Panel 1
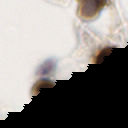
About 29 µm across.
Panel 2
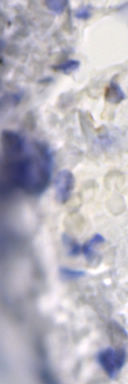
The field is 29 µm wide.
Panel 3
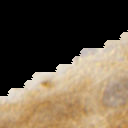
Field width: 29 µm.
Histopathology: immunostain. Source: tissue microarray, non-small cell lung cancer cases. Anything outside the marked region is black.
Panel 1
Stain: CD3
Tissue: alveoli
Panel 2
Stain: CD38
Tissue: alveoli
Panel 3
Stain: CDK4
Tissue: tumor